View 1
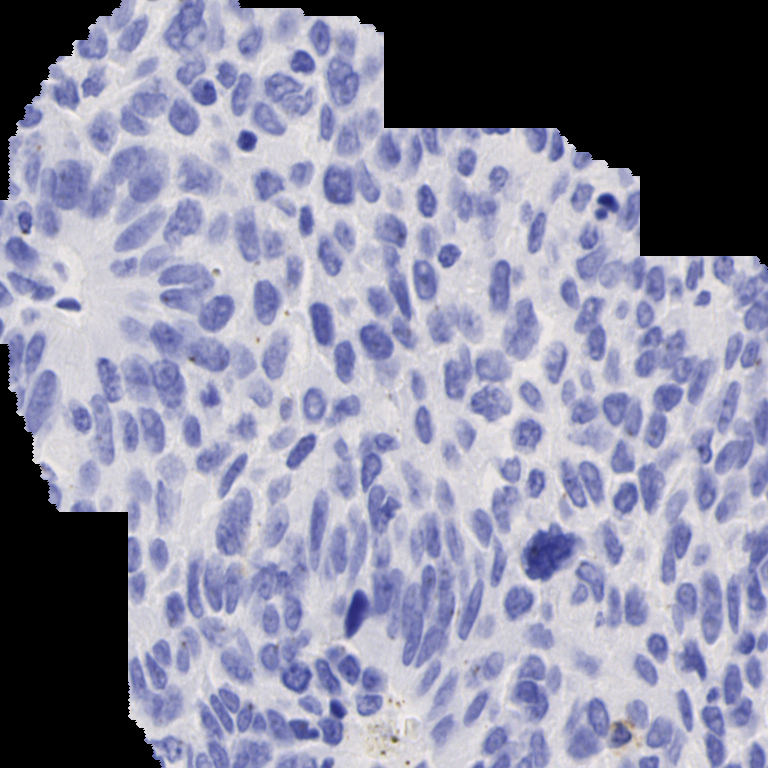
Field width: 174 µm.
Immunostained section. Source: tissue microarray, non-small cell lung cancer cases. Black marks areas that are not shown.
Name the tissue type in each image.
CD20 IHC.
Tumor.
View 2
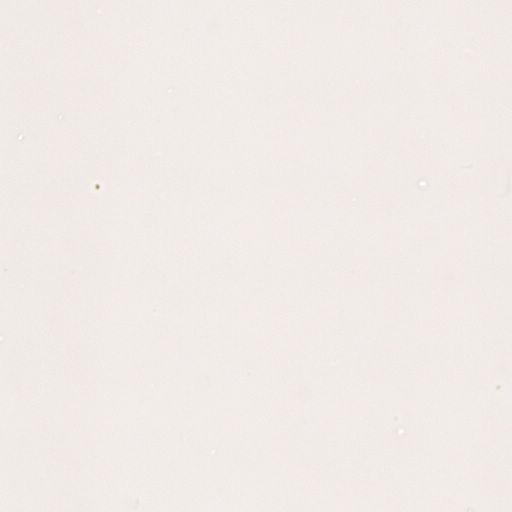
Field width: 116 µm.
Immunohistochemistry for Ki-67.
Background.